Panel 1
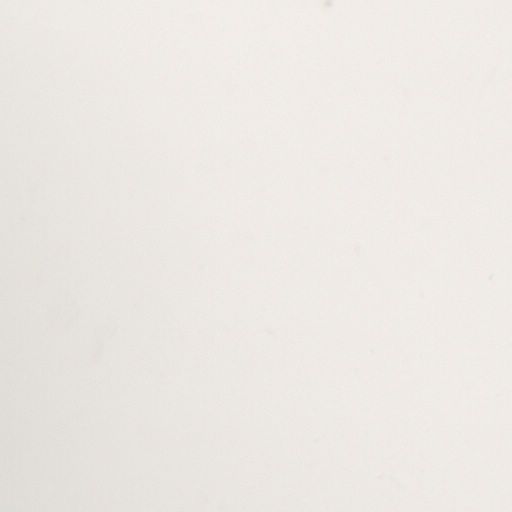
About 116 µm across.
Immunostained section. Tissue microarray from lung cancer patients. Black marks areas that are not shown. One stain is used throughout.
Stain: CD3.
Background.
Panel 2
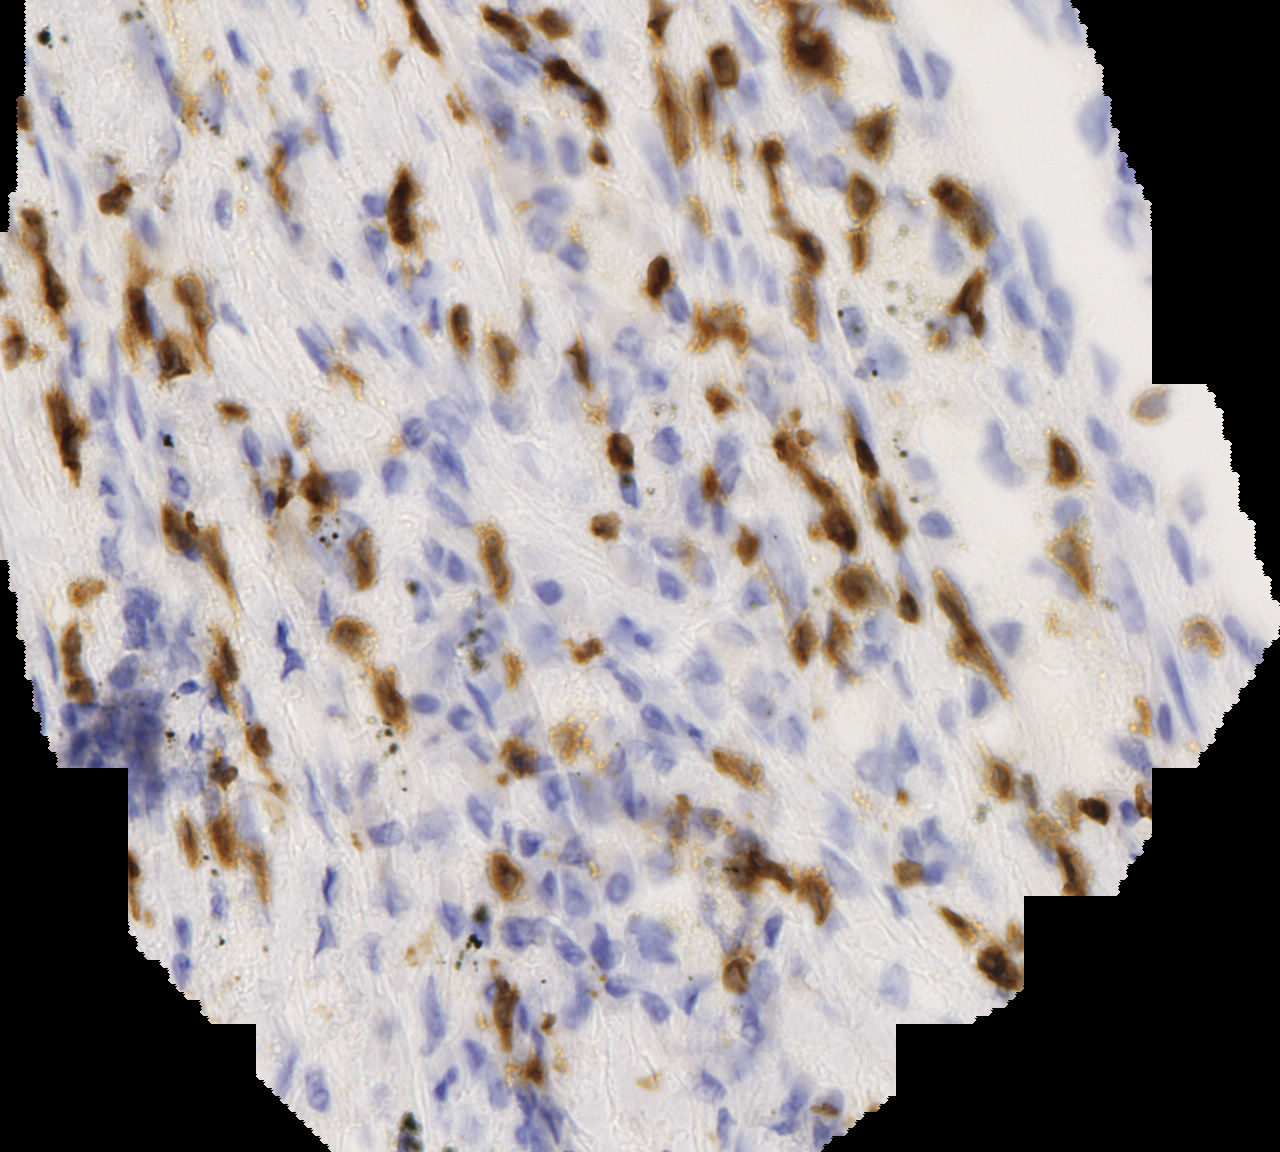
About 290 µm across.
This field shows stromal tissue.
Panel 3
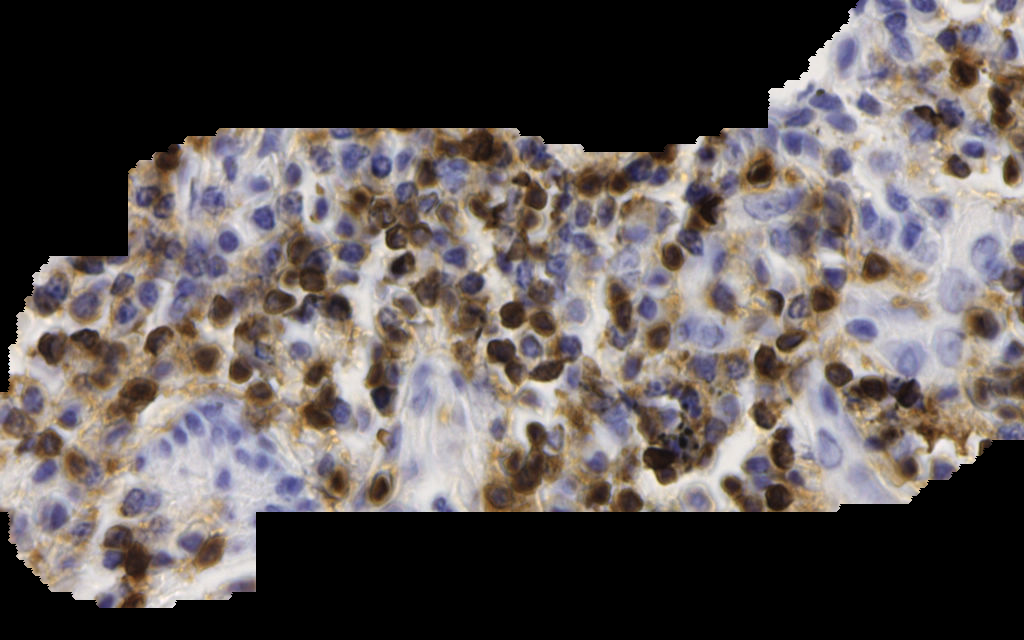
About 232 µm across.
Immune cells.